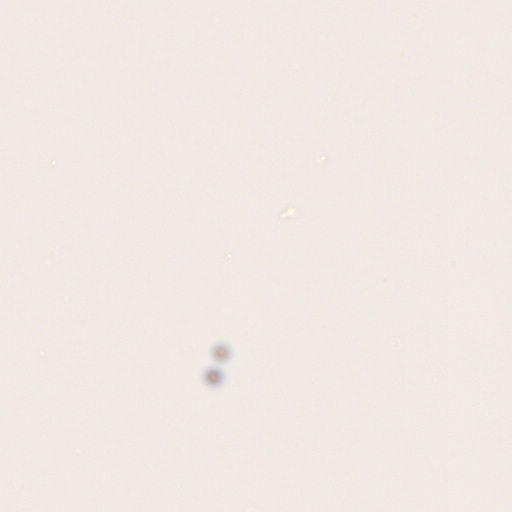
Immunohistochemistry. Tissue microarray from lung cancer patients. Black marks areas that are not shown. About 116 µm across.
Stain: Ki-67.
Background.